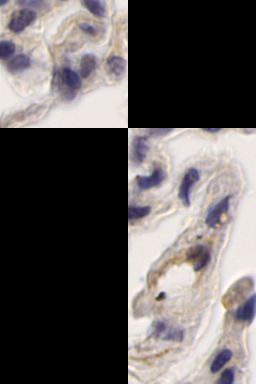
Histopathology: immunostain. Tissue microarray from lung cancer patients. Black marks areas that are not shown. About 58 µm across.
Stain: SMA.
The region was marked as alveoli.